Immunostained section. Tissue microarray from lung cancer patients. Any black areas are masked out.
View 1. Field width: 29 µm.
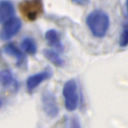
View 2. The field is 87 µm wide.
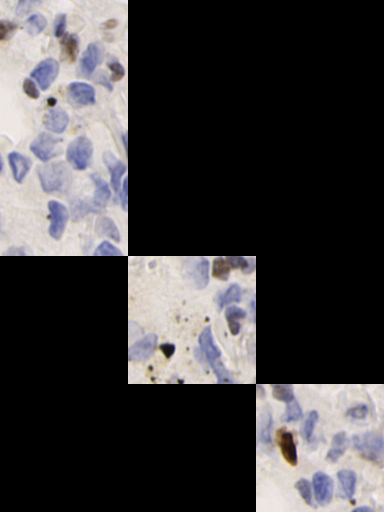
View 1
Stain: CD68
Tissue: alveoli
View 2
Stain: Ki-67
Tissue: alveoli